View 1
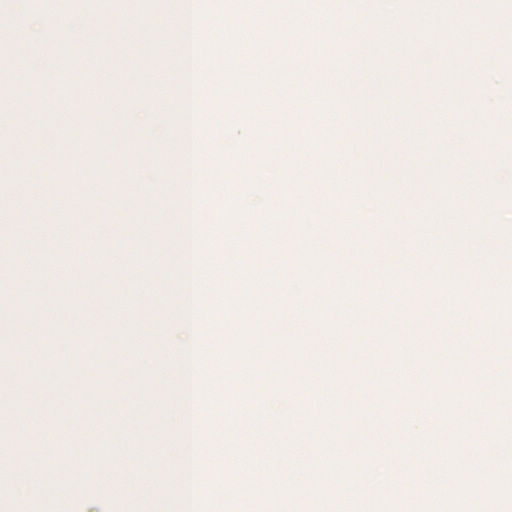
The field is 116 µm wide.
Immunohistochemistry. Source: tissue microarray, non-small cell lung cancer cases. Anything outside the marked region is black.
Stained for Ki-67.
{"tissue": "background"}
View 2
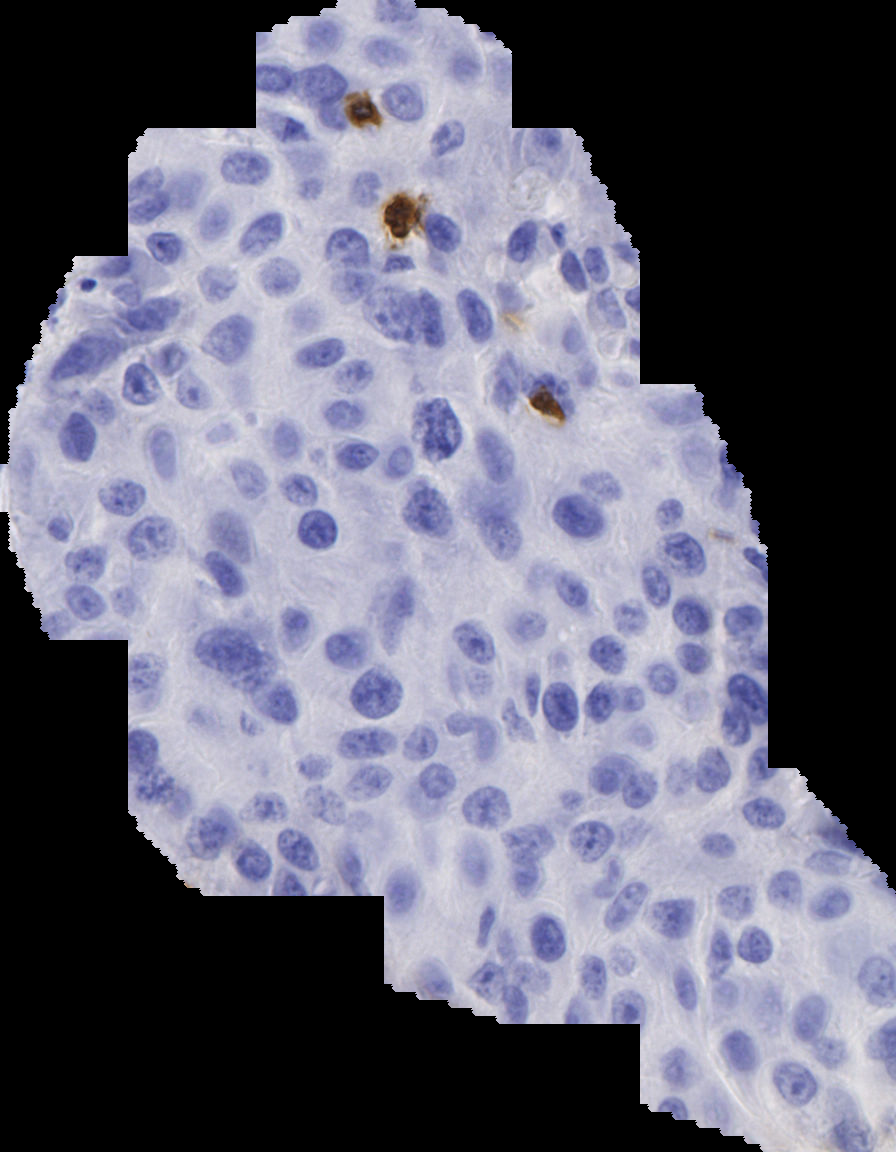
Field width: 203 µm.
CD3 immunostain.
{"tissue": "tumor"}